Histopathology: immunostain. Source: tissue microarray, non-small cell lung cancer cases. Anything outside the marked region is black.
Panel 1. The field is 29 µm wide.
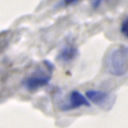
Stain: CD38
Tissue: alveoli
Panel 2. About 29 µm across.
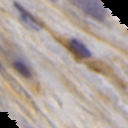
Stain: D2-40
Tissue: stroma
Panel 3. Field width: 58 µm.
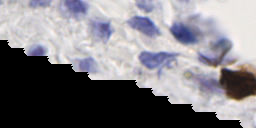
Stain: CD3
Tissue: alveoli
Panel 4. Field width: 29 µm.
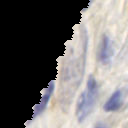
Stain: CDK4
Tissue: stroma